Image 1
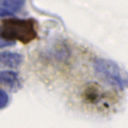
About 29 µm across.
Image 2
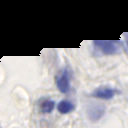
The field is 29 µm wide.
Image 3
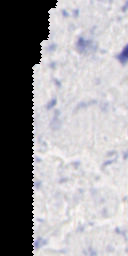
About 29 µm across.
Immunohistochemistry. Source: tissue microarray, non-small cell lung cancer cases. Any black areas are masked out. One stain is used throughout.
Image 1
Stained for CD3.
Alveolar tissue.
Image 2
The region was marked as alveolar tissue.
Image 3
The field consists mainly of necrosis.